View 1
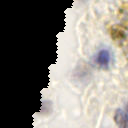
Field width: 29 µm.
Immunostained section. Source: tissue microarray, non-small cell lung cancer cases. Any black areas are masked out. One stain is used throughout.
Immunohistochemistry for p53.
This field shows alveoli.
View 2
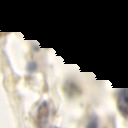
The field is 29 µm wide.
The field consists mainly of alveoli.
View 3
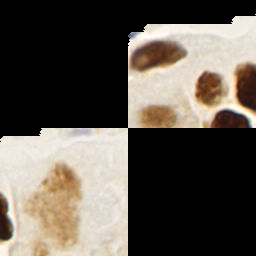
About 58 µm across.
The field consists mainly of tumor cells.
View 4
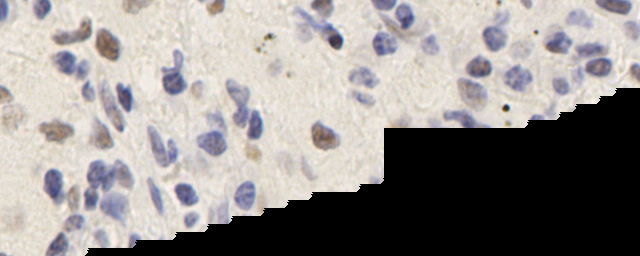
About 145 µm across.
Stromal tissue.
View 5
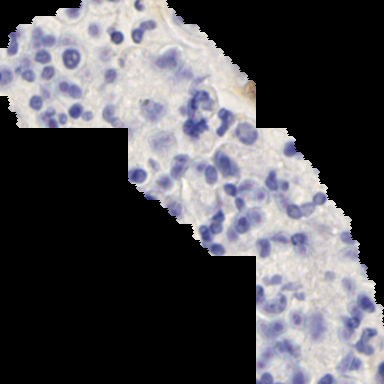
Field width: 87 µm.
Immune cells.
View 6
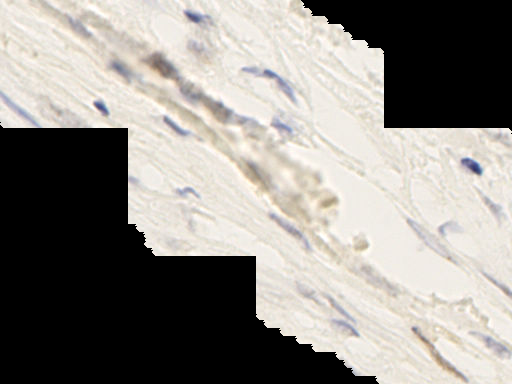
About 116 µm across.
This field shows stromal tissue.